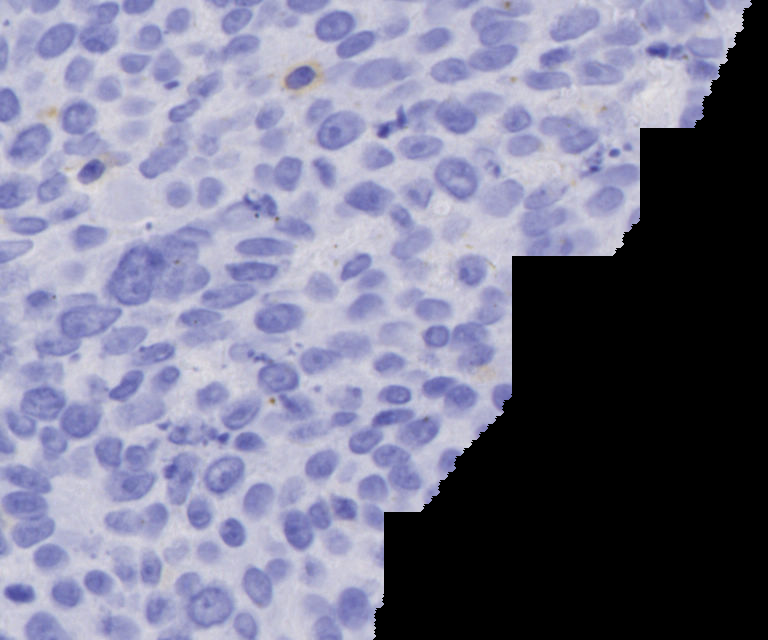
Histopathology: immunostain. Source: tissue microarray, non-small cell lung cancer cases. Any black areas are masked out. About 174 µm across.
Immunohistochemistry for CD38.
This field shows tumor tissue.